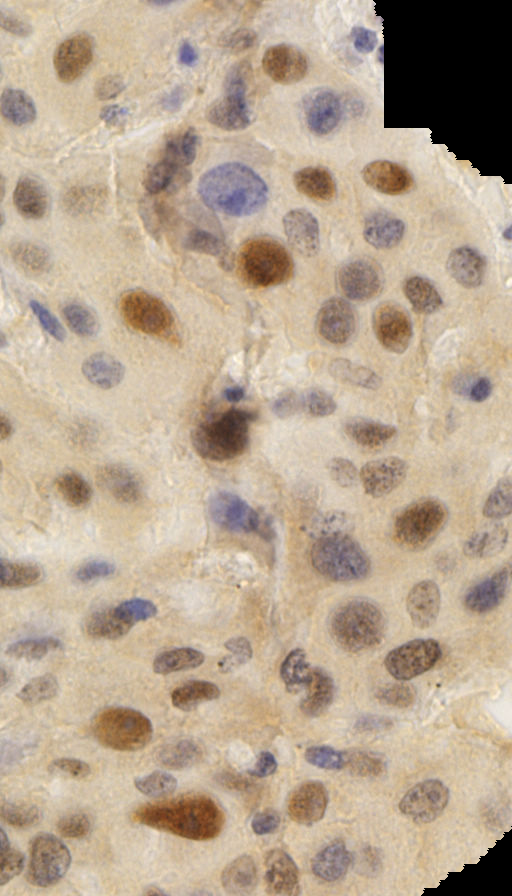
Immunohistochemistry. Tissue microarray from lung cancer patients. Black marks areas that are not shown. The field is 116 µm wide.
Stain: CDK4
Tissue: tumor